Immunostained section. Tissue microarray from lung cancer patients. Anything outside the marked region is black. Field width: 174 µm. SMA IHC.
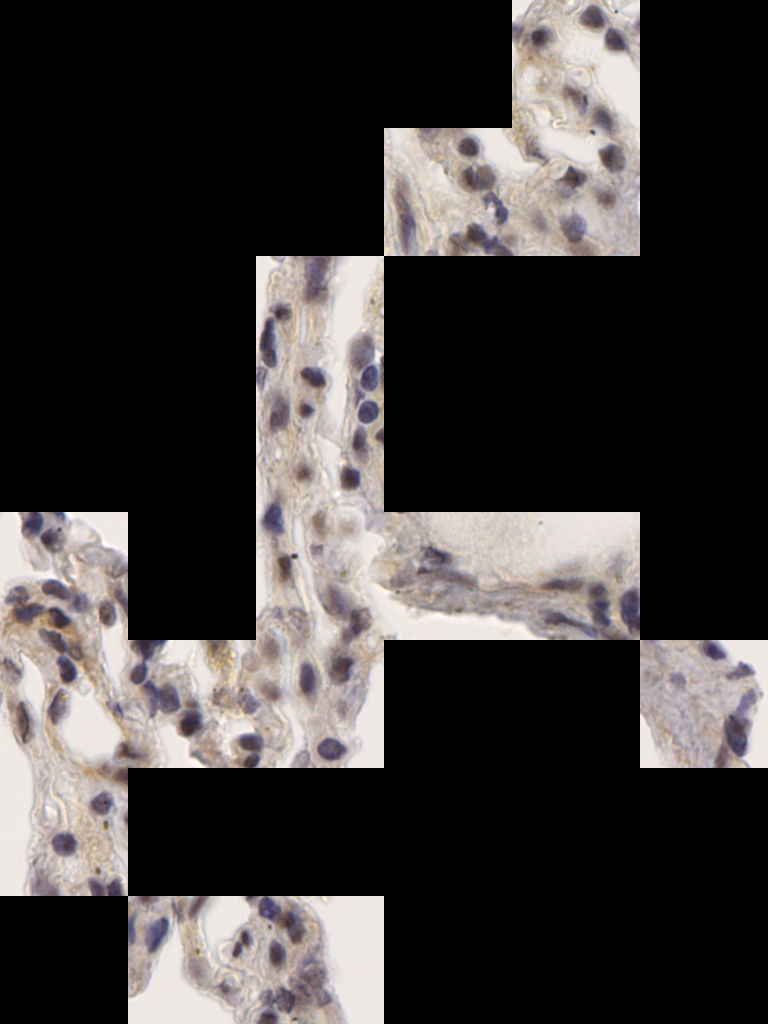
Tissue: alveoli